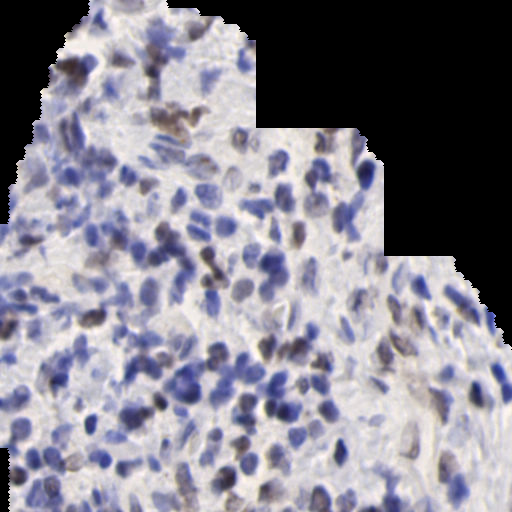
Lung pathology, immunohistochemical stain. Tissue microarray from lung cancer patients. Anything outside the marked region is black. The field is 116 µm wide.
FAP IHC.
This field shows immune cells.